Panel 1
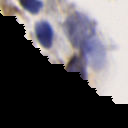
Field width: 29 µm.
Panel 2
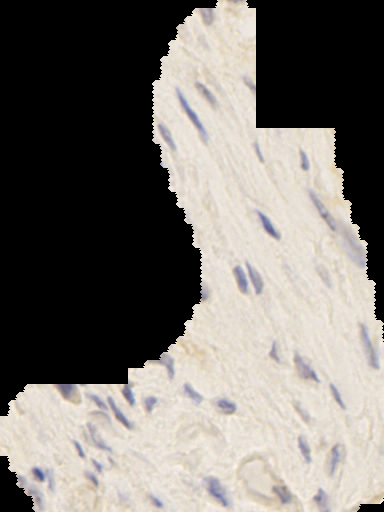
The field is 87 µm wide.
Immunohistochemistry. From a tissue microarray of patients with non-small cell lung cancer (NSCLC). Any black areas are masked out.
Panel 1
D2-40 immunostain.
This field shows alveoli.
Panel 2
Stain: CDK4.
This field shows stroma.